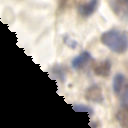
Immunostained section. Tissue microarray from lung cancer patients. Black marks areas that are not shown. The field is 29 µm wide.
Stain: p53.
Tissue type: alveoli.